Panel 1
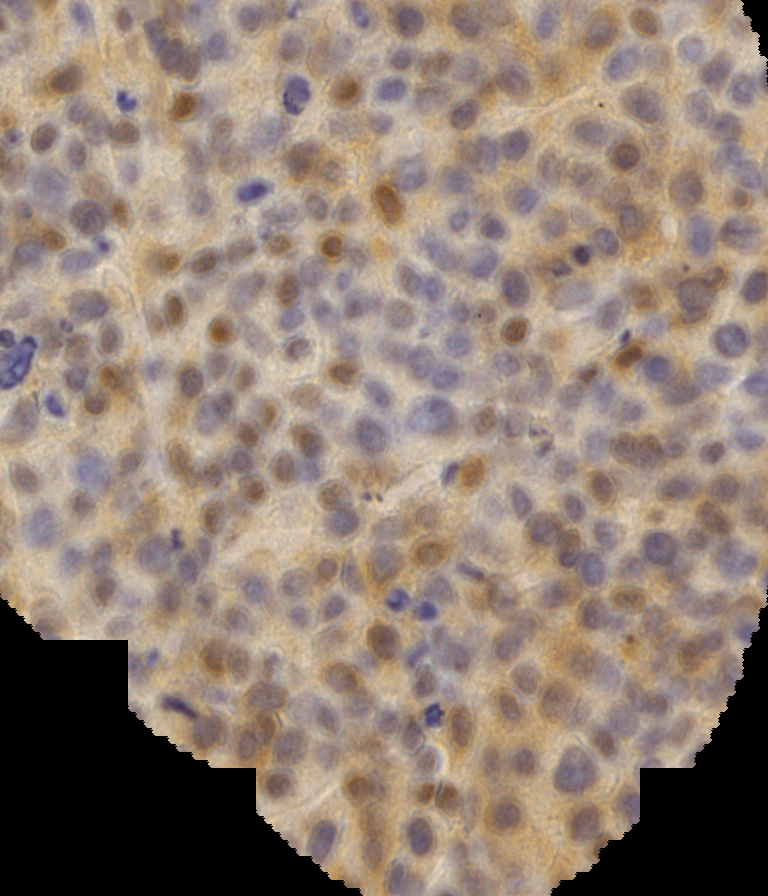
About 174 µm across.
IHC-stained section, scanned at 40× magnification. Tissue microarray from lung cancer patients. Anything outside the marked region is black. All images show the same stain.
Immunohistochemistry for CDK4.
This field shows tumor cells.
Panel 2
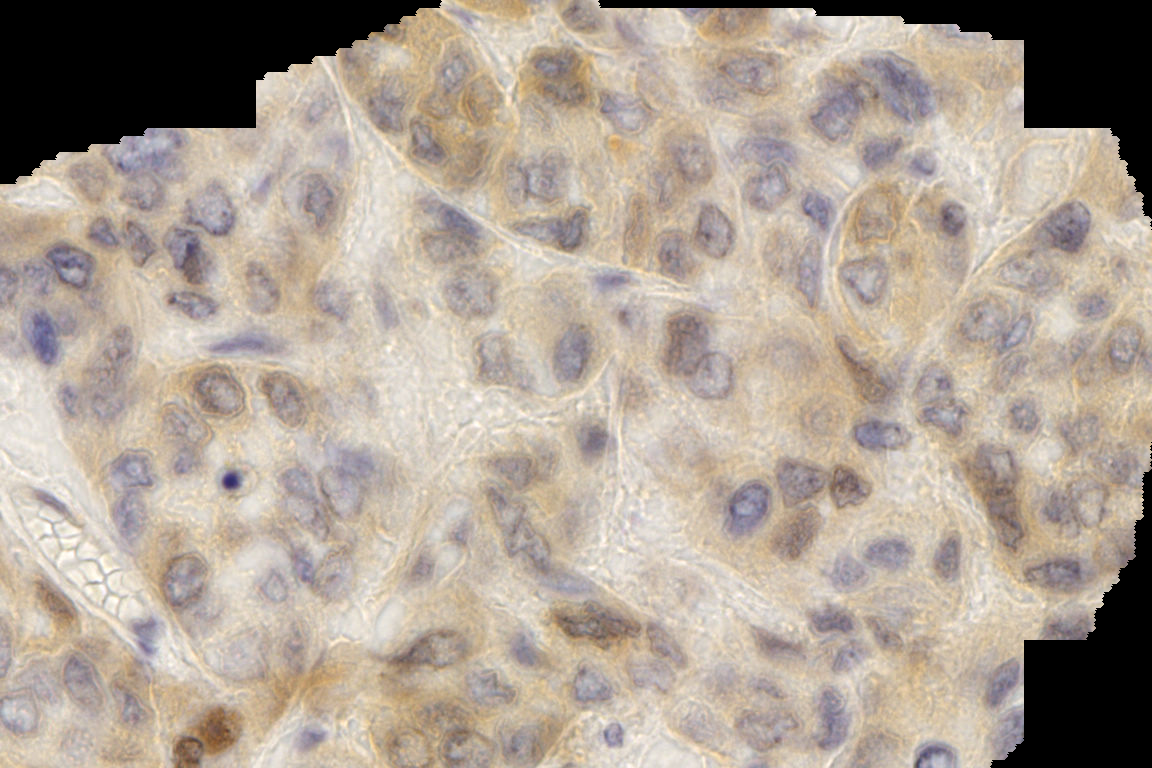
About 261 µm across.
Predominantly tumor cells.
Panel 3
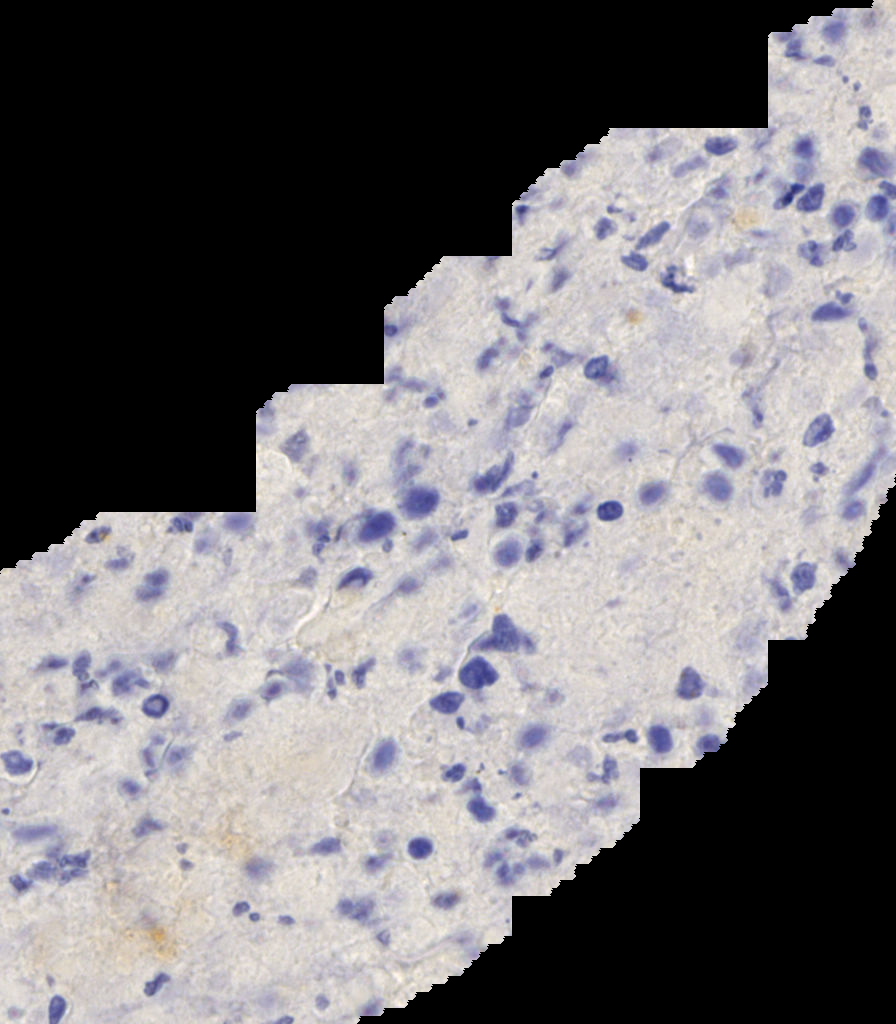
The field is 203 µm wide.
Predominantly stroma.